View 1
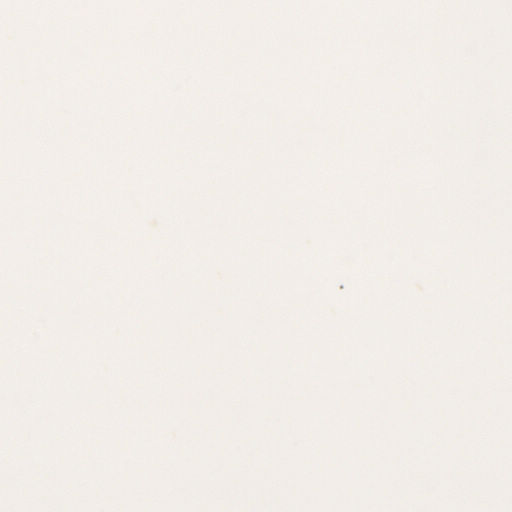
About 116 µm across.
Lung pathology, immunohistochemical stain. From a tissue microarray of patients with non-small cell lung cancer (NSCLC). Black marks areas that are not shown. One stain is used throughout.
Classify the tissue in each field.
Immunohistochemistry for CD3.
Background.
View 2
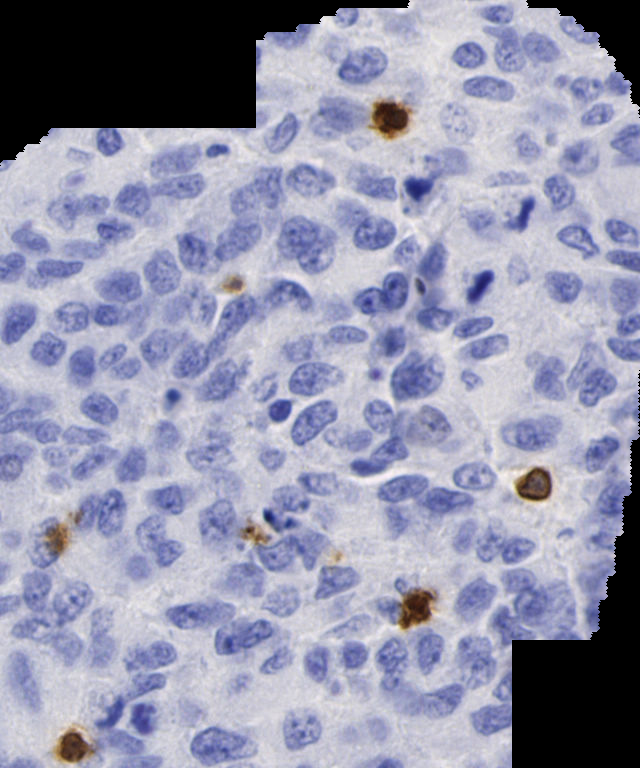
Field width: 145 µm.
Tumor cells.
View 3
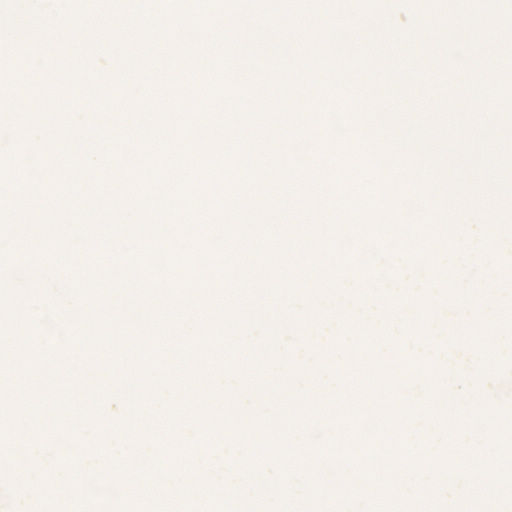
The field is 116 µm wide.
Background.